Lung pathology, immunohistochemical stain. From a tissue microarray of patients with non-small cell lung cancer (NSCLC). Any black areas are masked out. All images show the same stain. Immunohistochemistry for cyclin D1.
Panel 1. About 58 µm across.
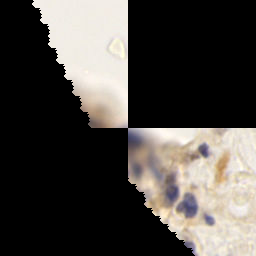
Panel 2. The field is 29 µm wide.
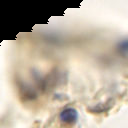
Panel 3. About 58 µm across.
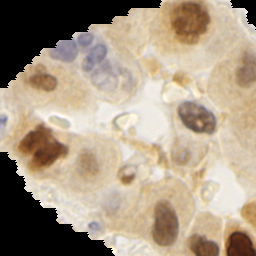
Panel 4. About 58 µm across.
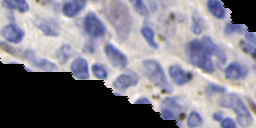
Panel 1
Tissue: alveoli
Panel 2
Tissue: alveoli
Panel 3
Tissue: tumor
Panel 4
Tissue: stroma